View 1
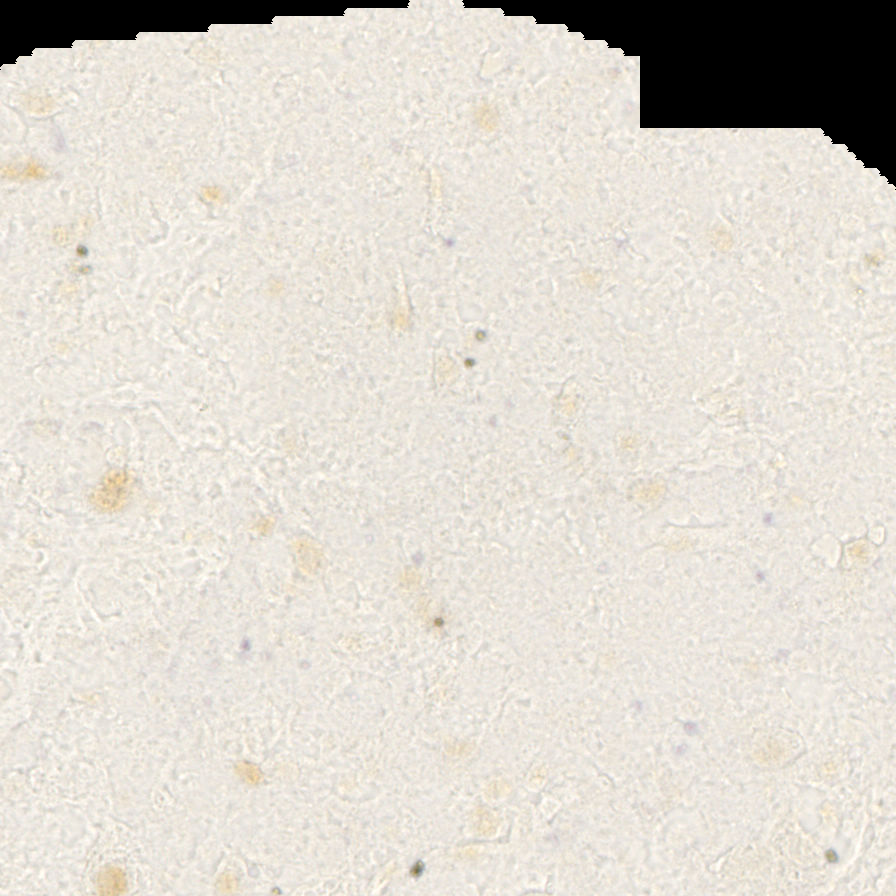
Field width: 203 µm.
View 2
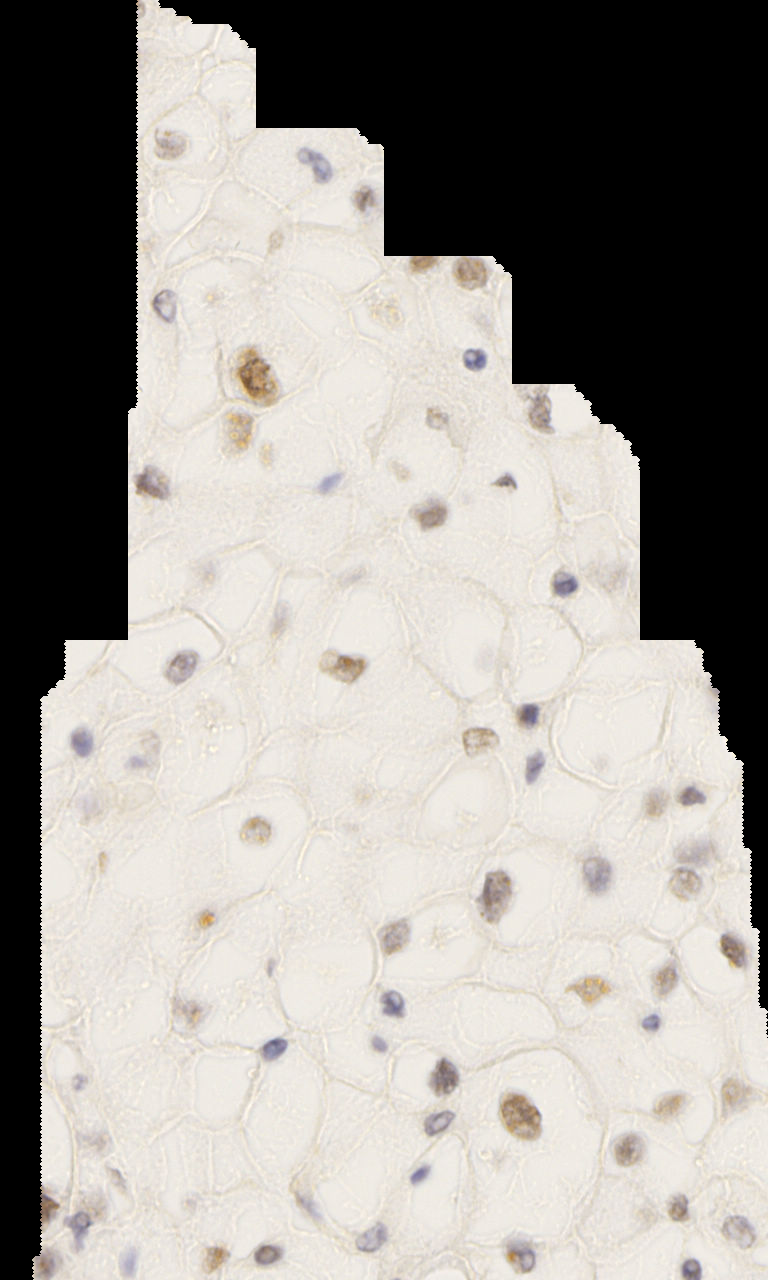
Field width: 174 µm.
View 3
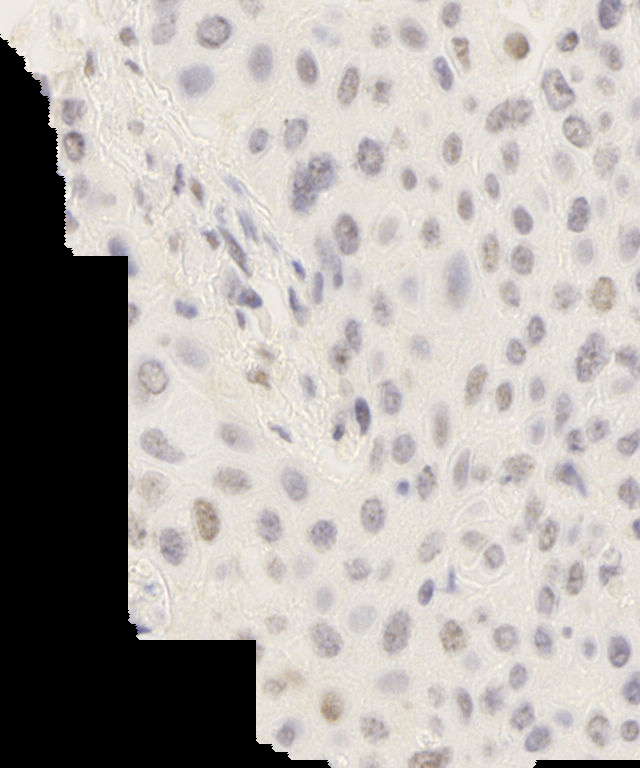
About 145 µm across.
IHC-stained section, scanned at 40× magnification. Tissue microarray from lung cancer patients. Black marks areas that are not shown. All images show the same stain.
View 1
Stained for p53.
Predominantly necrosis.
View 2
Tissue type: tumor cells.
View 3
The field consists mainly of tumor cells.